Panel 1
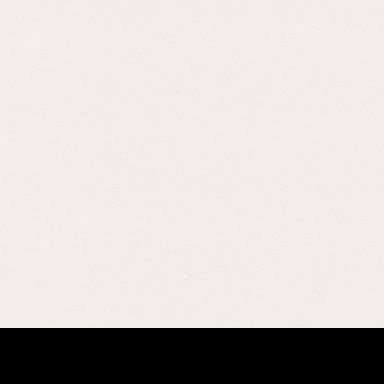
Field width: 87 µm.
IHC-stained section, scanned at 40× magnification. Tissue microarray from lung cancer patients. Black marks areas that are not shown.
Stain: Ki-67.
Background.
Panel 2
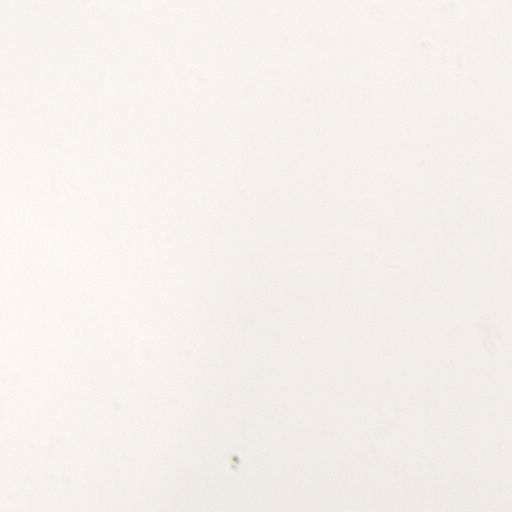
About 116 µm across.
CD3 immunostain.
Background.
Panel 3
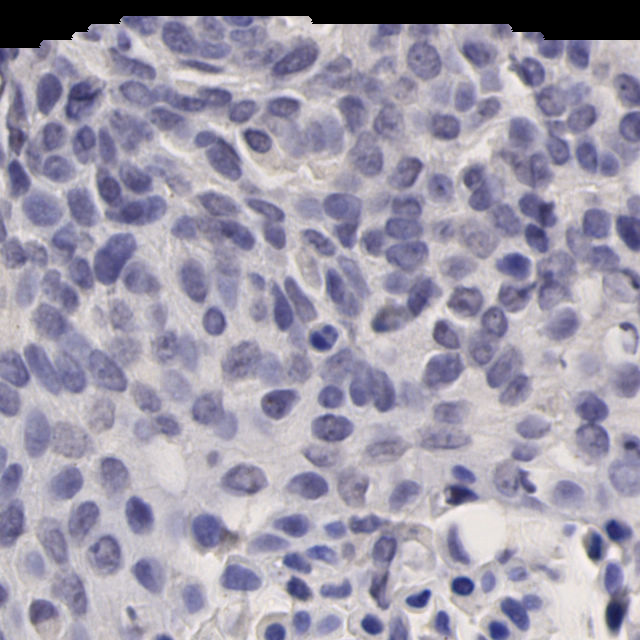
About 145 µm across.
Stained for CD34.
The field consists mainly of tumor cells.